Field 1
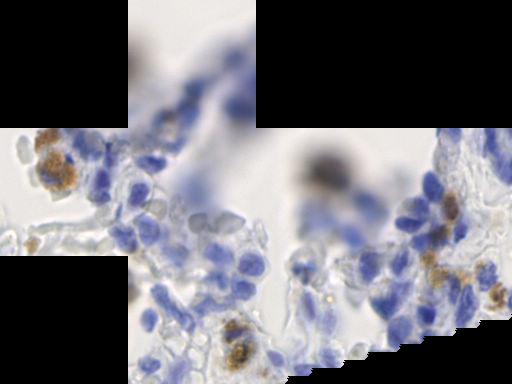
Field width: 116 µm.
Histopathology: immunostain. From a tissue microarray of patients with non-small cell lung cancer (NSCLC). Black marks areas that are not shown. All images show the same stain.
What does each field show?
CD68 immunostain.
Alveolar tissue.
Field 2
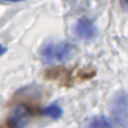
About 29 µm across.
Alveolar tissue.